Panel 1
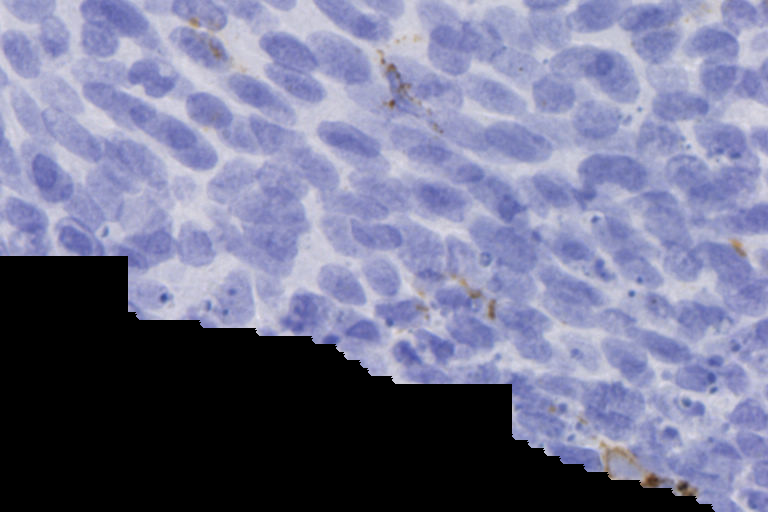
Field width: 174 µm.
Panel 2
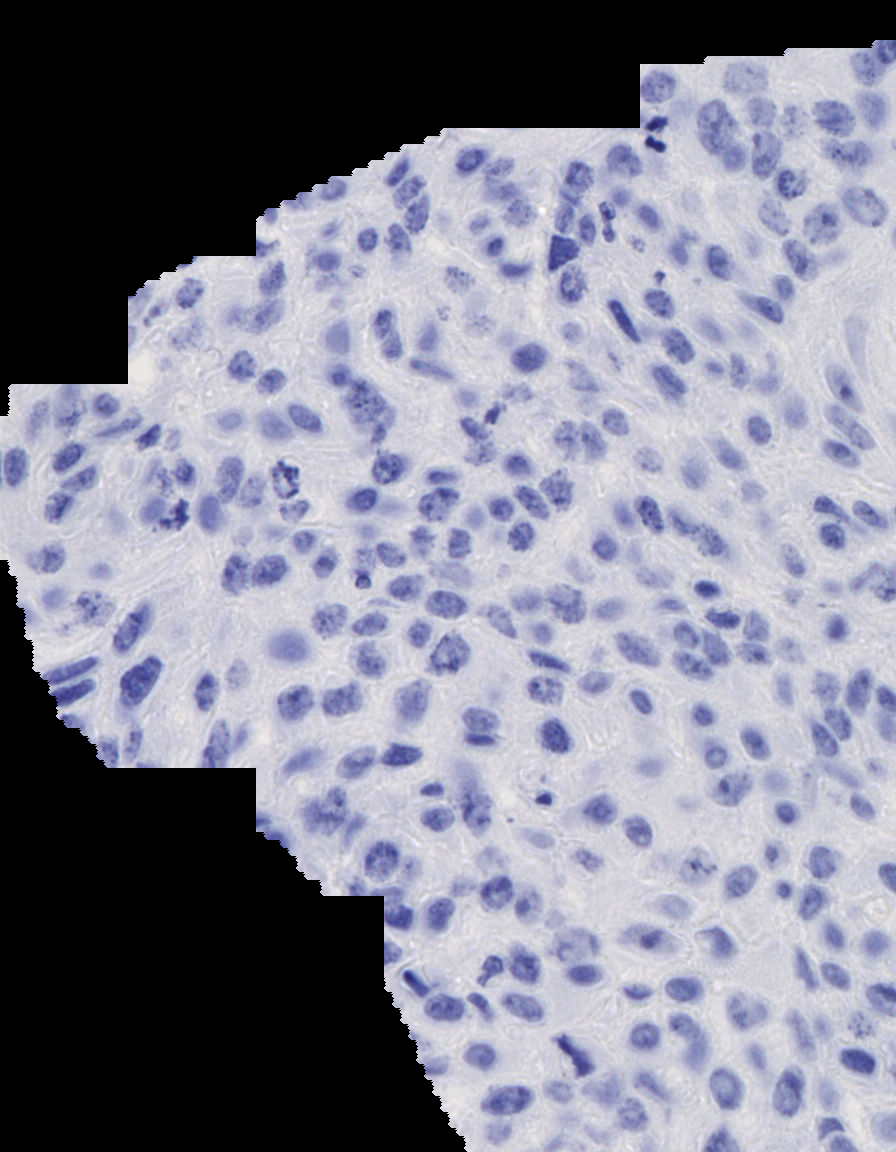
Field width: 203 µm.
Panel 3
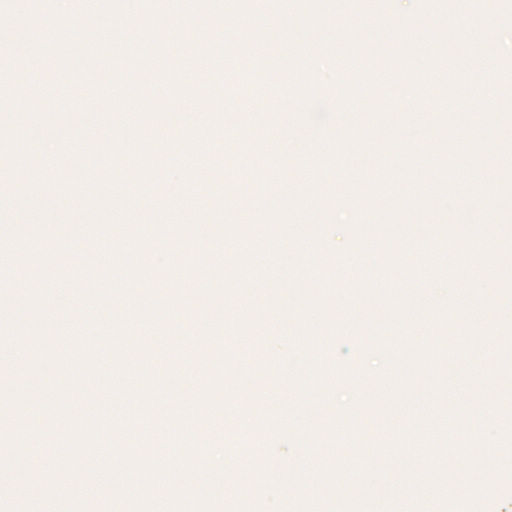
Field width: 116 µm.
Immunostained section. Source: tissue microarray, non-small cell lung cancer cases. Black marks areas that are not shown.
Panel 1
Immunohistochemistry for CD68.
Predominantly tumor.
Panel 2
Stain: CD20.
This field shows tumor.
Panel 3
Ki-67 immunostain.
Tissue type: background.